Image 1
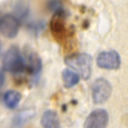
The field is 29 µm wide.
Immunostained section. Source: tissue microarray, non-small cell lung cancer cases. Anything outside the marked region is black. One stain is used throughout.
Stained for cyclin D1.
This field shows alveoli.
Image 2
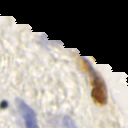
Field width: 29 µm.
The field consists mainly of alveoli.
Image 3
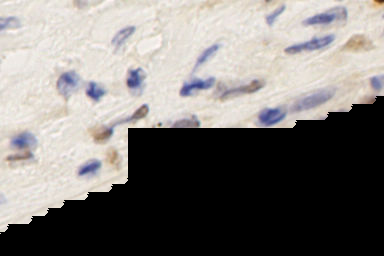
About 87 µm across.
Tissue type: stroma.
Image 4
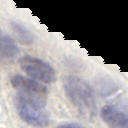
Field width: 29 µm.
Tissue type: tumor tissue.